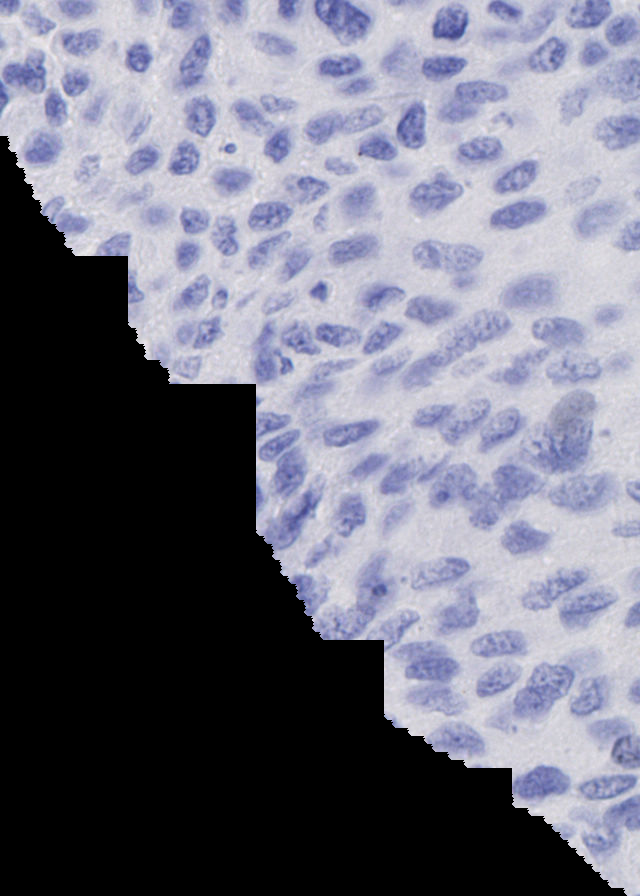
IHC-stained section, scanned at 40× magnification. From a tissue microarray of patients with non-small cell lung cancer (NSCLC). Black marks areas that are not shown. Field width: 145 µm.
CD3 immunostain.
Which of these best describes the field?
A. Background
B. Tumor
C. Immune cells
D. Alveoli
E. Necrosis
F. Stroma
B. Tumor